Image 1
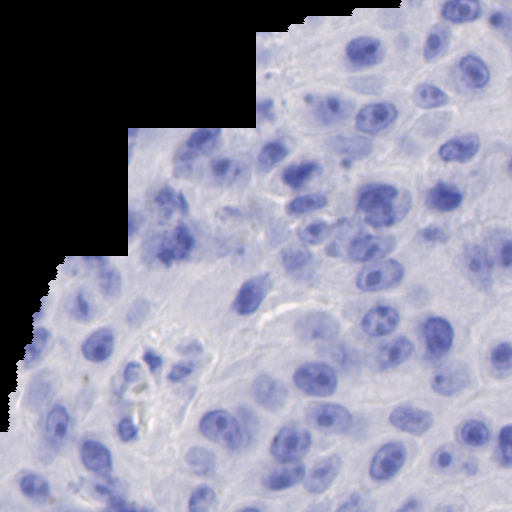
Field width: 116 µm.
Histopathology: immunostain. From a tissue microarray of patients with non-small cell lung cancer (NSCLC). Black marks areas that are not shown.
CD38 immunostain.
This field shows tumor tissue.
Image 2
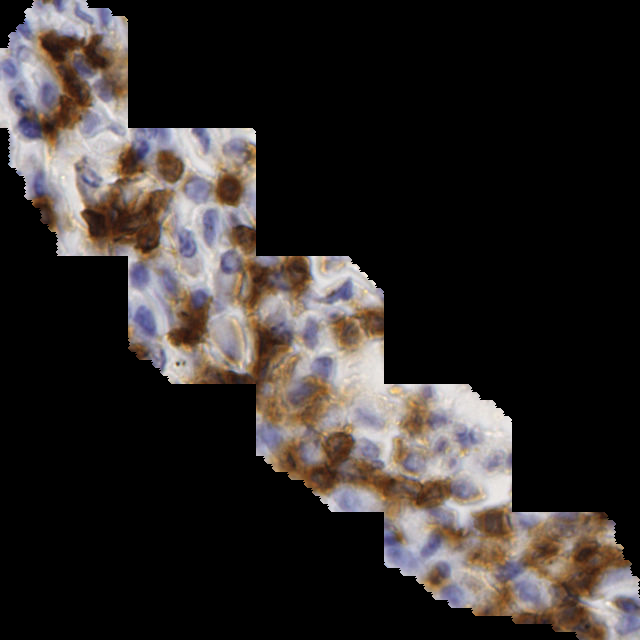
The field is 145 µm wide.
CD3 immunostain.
Tissue type: immune cells.